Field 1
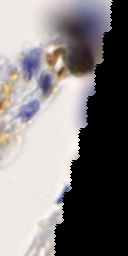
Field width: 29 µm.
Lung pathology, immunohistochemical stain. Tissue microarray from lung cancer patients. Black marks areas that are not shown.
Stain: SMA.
{"tissue": "alveoli"}
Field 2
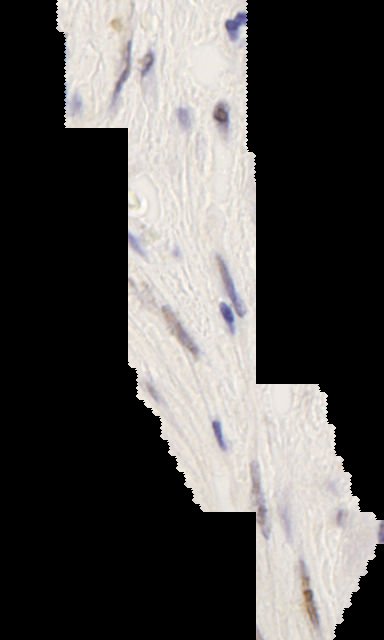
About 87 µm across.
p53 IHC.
{"tissue": "stroma"}